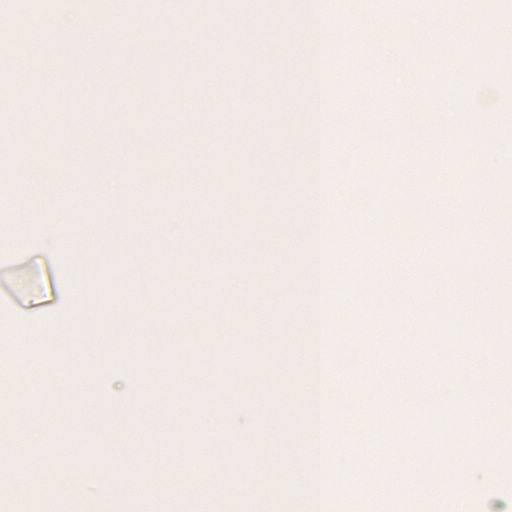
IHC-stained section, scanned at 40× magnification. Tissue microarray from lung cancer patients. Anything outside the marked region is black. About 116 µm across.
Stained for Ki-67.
Background.